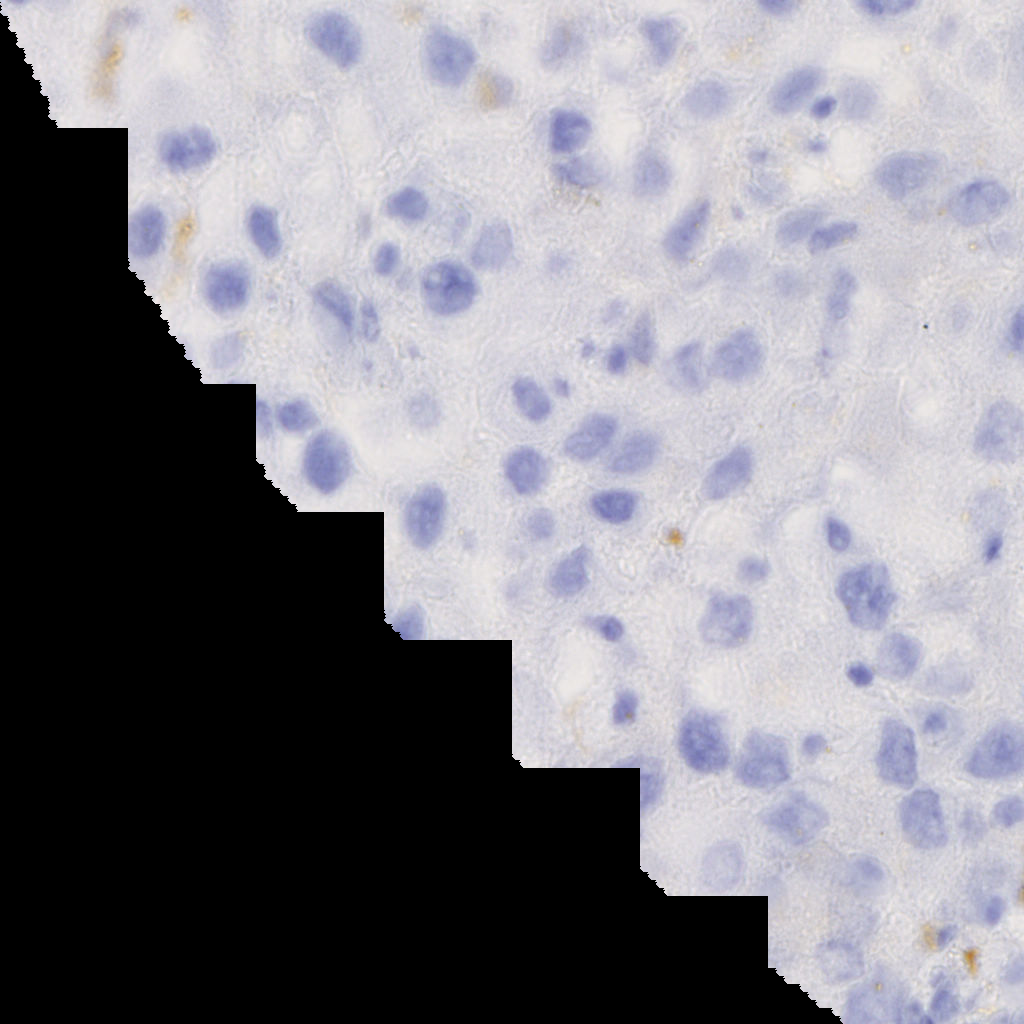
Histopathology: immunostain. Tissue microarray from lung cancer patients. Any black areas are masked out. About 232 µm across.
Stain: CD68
Tissue: tumor